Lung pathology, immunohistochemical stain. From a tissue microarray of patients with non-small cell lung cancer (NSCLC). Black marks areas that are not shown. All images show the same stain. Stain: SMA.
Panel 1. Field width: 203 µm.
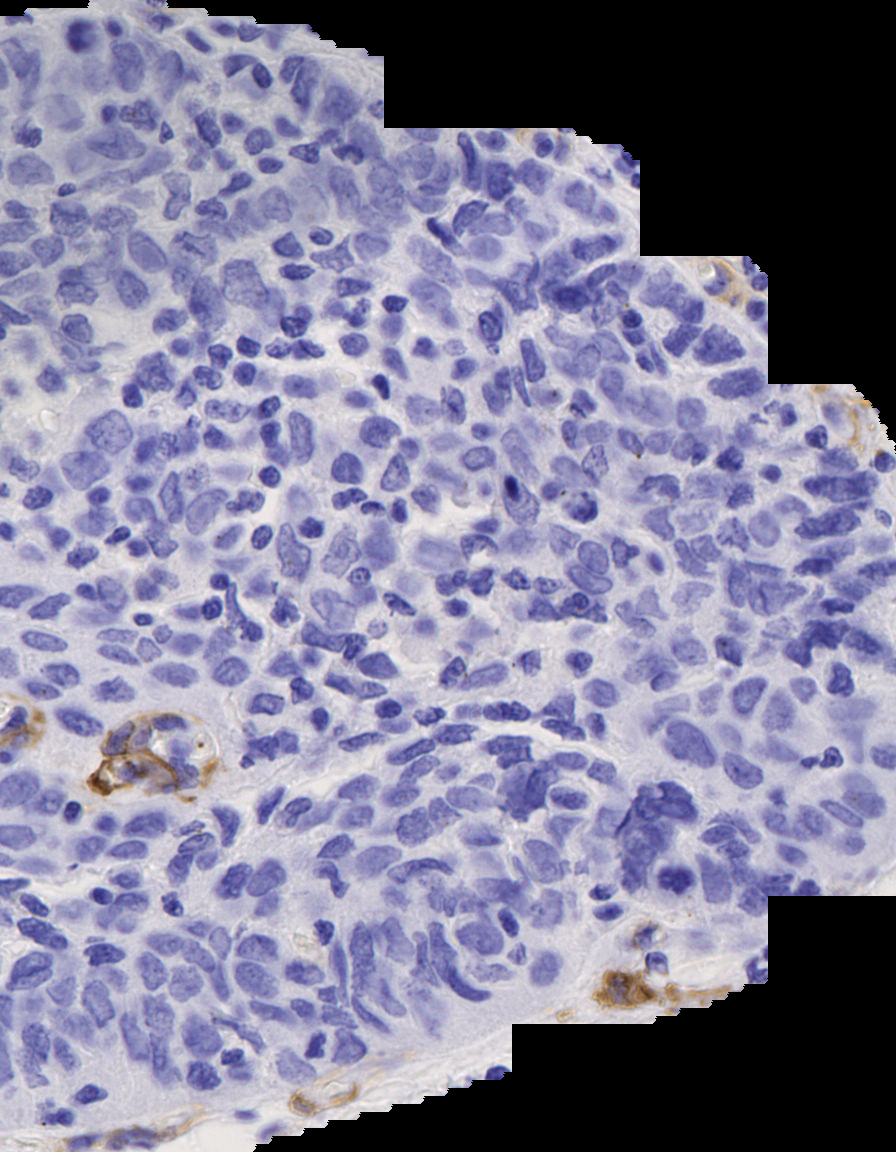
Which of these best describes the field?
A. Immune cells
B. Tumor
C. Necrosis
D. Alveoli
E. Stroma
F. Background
B. Tumor
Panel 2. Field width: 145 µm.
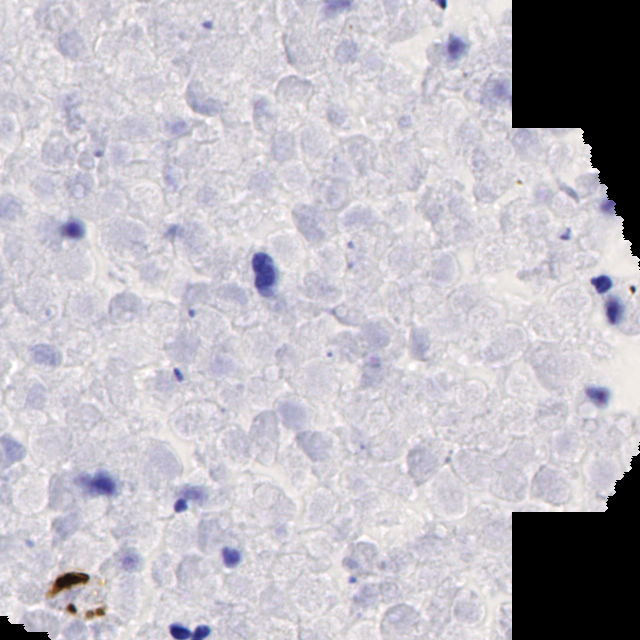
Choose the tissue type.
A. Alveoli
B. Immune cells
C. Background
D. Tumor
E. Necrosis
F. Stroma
E. Necrosis